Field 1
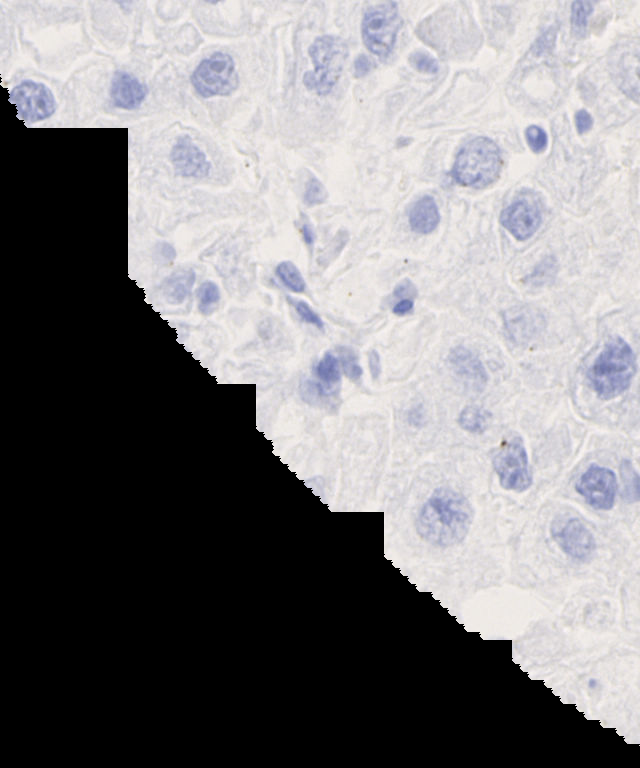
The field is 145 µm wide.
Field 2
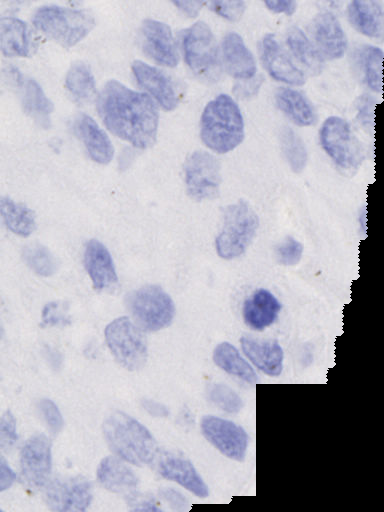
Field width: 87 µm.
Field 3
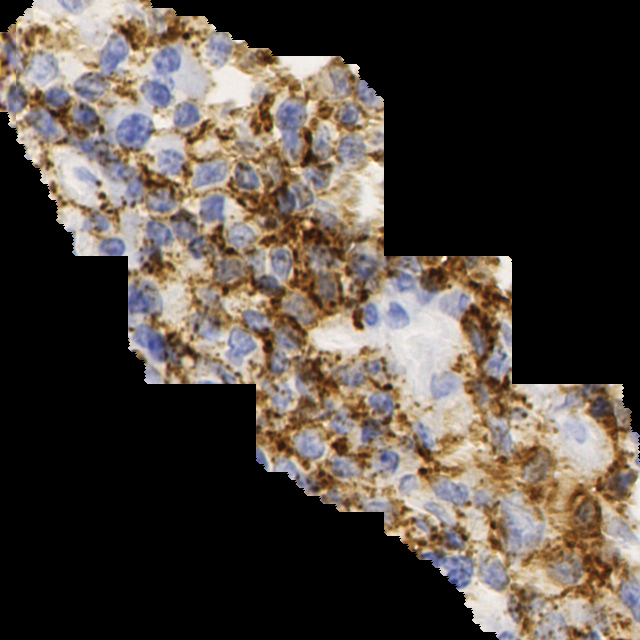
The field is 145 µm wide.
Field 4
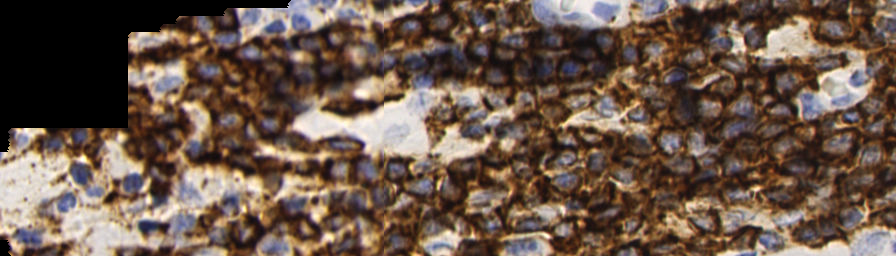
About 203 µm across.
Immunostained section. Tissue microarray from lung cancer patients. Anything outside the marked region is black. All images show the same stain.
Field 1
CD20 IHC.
This field shows tumor.
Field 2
Tumor.
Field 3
This field shows immune cells.
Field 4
The region was marked as immune cells.